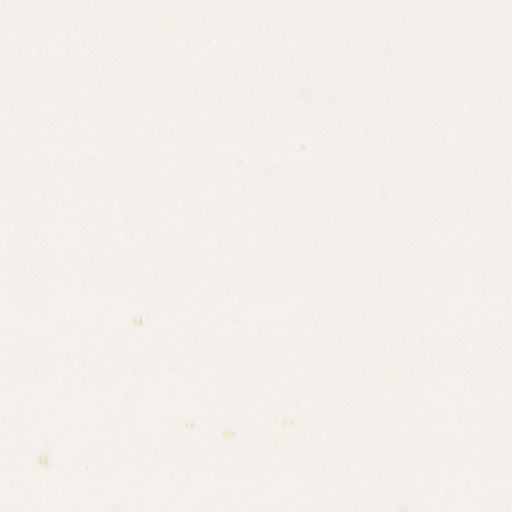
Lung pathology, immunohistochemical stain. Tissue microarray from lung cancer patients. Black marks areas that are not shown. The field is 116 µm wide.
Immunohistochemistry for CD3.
Tissue type: background.